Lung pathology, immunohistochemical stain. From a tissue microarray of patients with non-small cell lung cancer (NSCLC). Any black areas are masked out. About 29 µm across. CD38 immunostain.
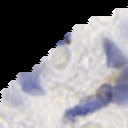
{"tissue": "alveoli"}